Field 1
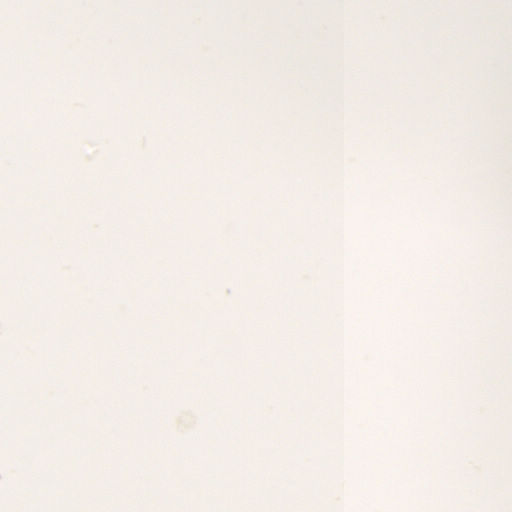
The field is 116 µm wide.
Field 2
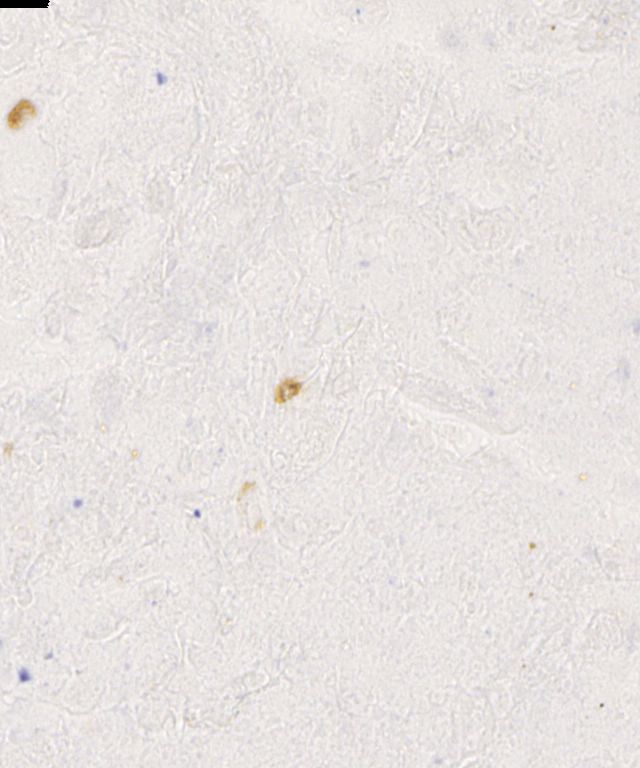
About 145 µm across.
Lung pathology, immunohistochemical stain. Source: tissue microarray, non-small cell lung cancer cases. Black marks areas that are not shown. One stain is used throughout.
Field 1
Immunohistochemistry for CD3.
Tissue type: background.
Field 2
The region was marked as necrosis.